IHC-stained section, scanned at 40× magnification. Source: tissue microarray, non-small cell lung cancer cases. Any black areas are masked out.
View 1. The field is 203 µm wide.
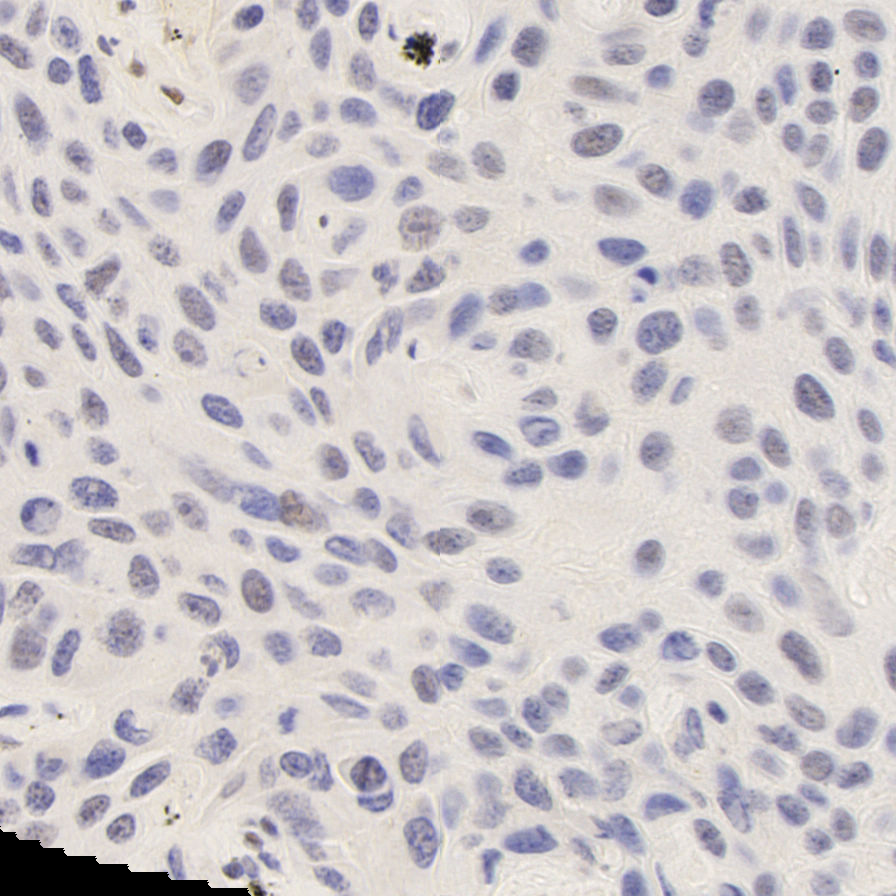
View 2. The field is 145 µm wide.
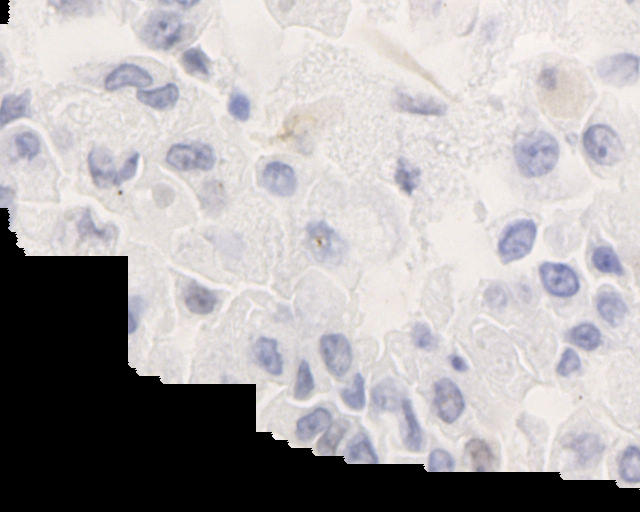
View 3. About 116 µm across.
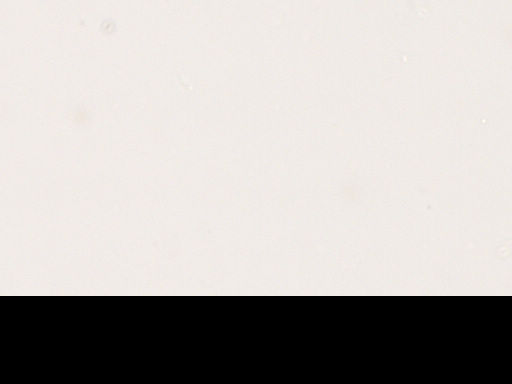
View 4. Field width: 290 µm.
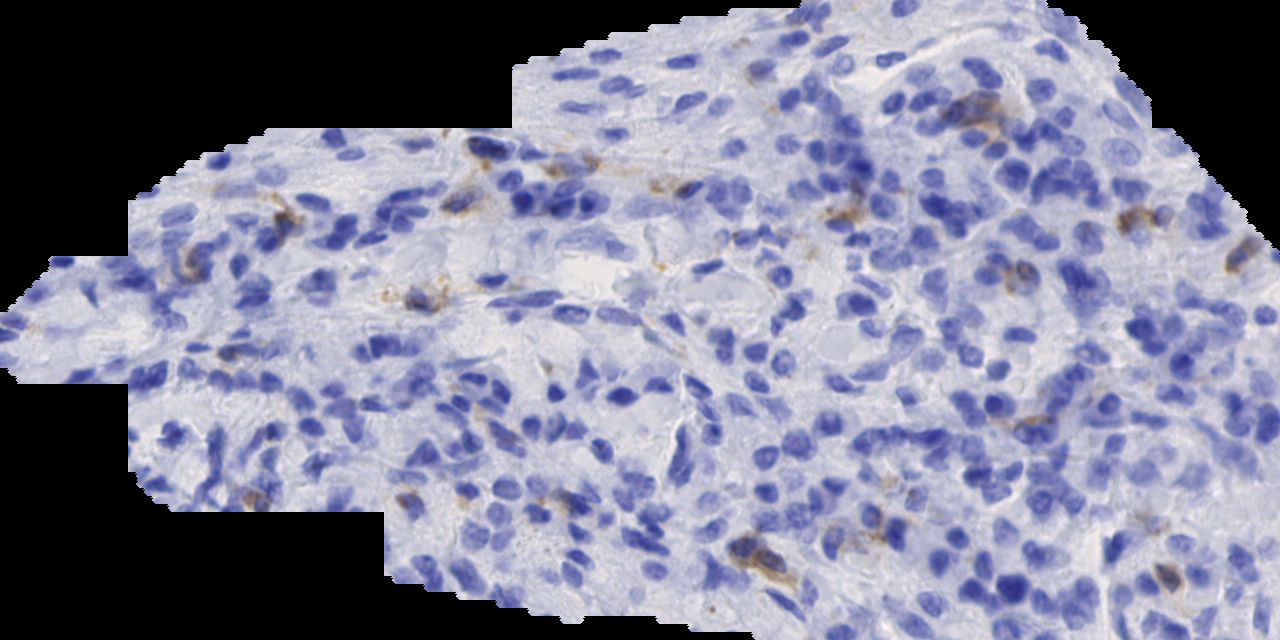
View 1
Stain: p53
Tissue: tumor
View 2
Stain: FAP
Tissue: tumor
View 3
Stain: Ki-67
Tissue: background
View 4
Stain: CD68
Tissue: stroma